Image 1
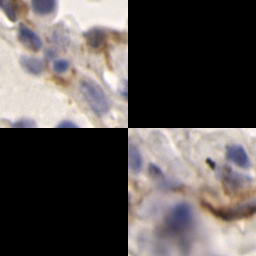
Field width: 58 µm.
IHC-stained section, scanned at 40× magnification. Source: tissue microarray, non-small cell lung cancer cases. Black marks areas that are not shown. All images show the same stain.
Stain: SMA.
Tissue type: alveoli.
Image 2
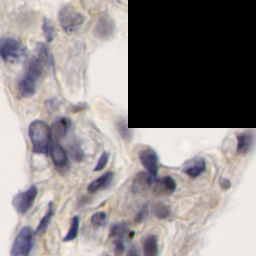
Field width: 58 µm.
The field consists mainly of alveoli.
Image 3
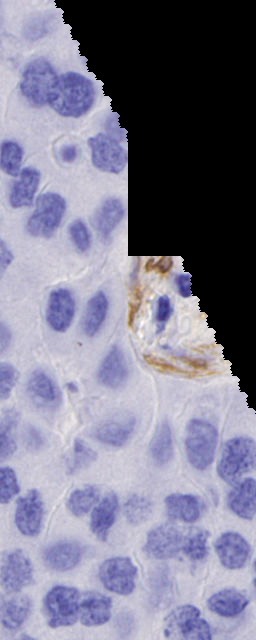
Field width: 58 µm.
Tumor cells.
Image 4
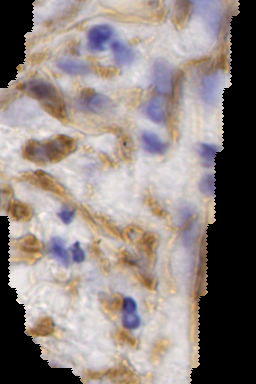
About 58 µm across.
Predominantly stroma.